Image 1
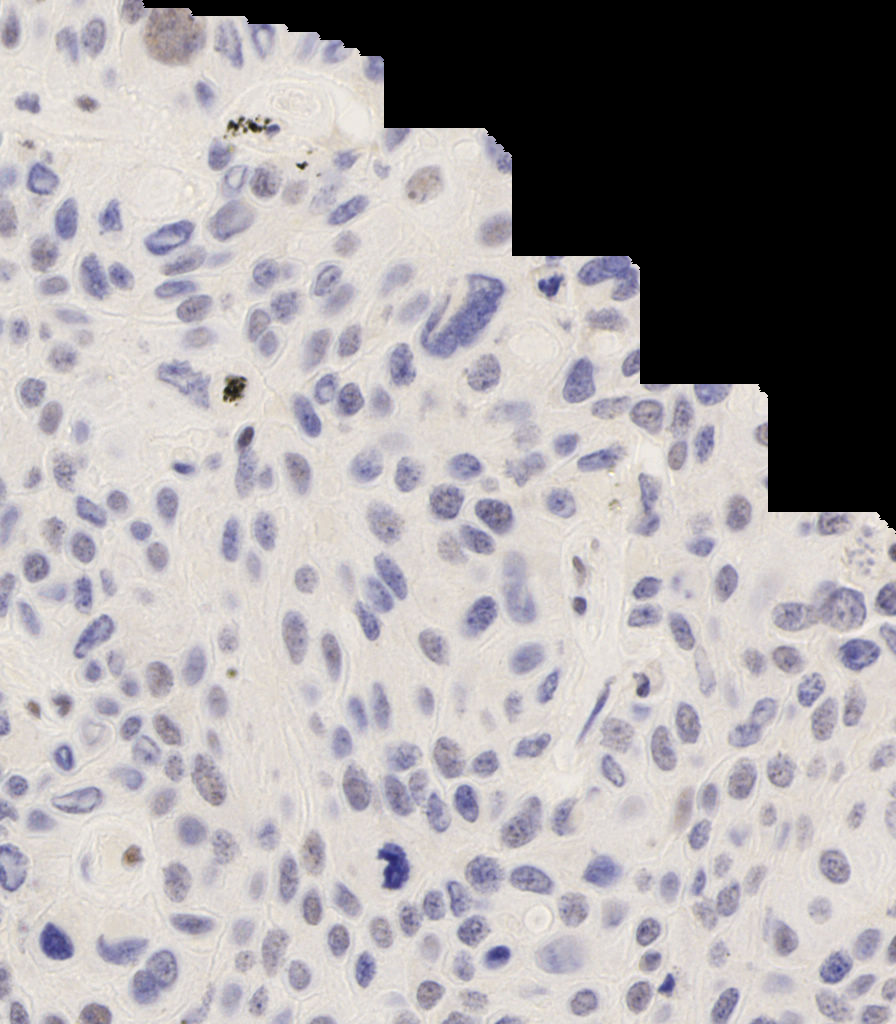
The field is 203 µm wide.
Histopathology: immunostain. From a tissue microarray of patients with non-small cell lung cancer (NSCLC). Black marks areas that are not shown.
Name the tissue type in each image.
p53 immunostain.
Tumor tissue.
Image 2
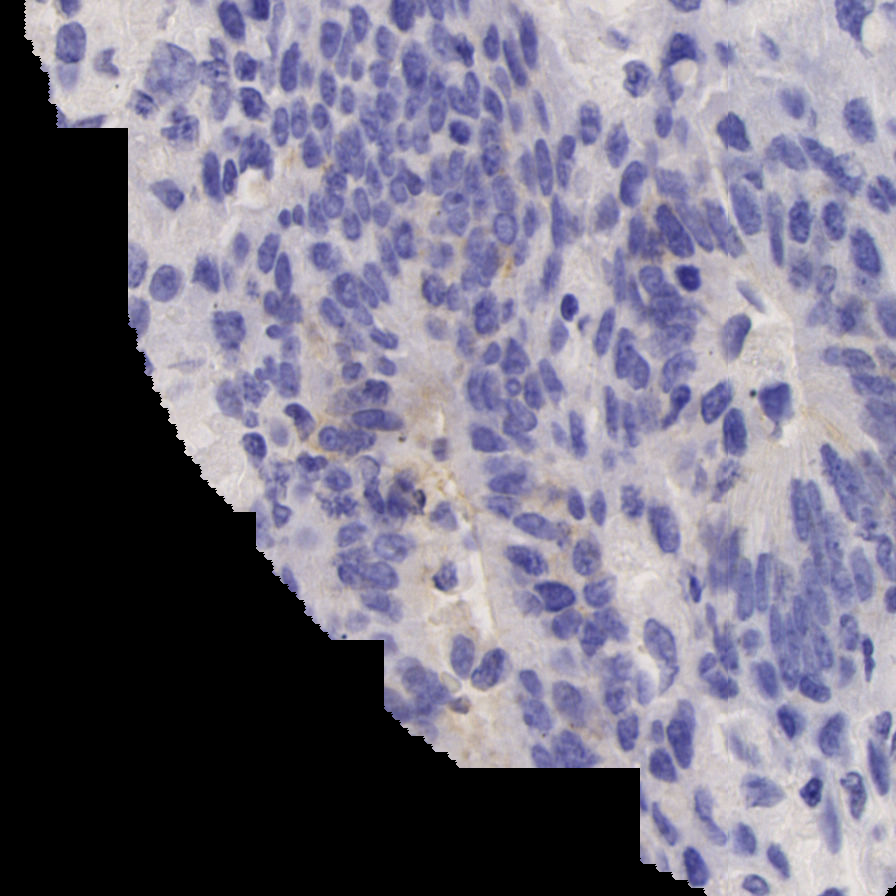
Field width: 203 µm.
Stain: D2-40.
Tumor tissue.
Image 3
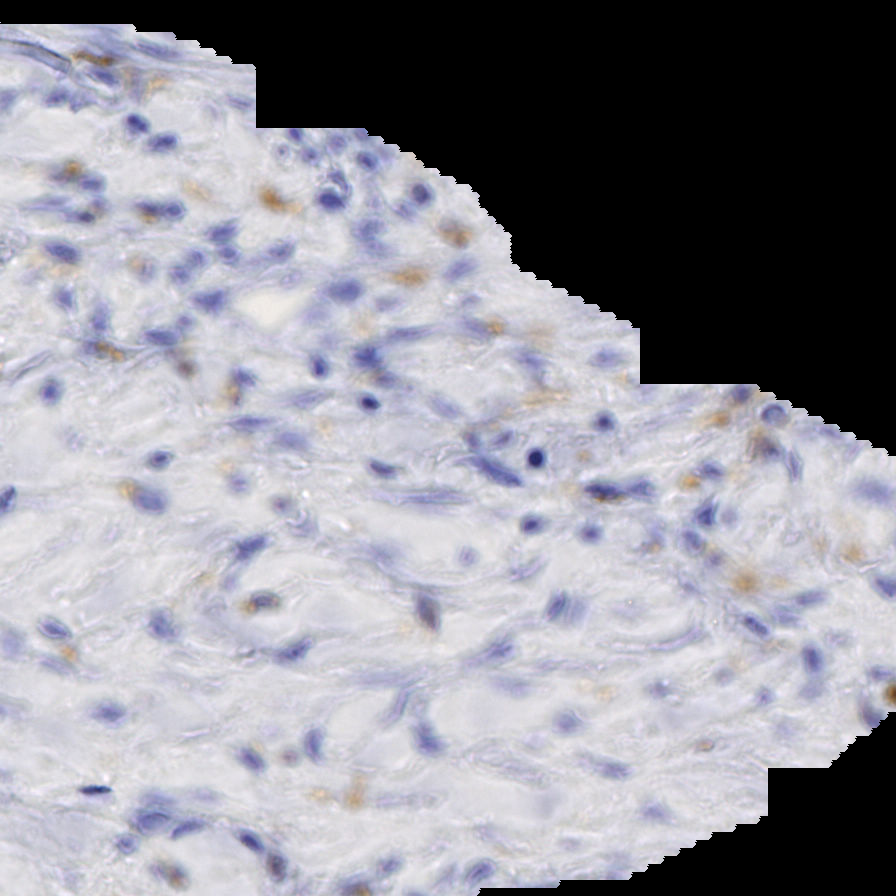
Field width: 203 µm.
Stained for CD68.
Stroma.